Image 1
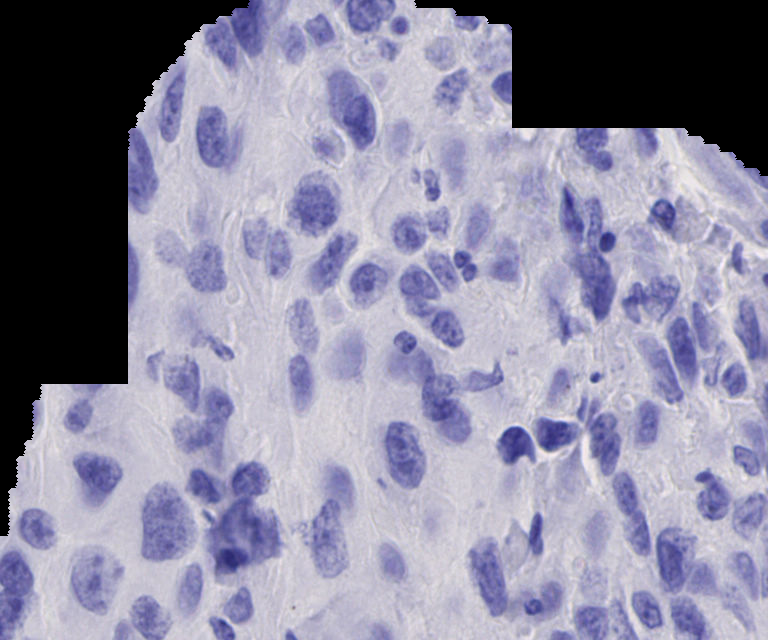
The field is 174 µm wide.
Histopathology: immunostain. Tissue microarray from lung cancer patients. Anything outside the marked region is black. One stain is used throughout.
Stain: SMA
Tissue: tumor
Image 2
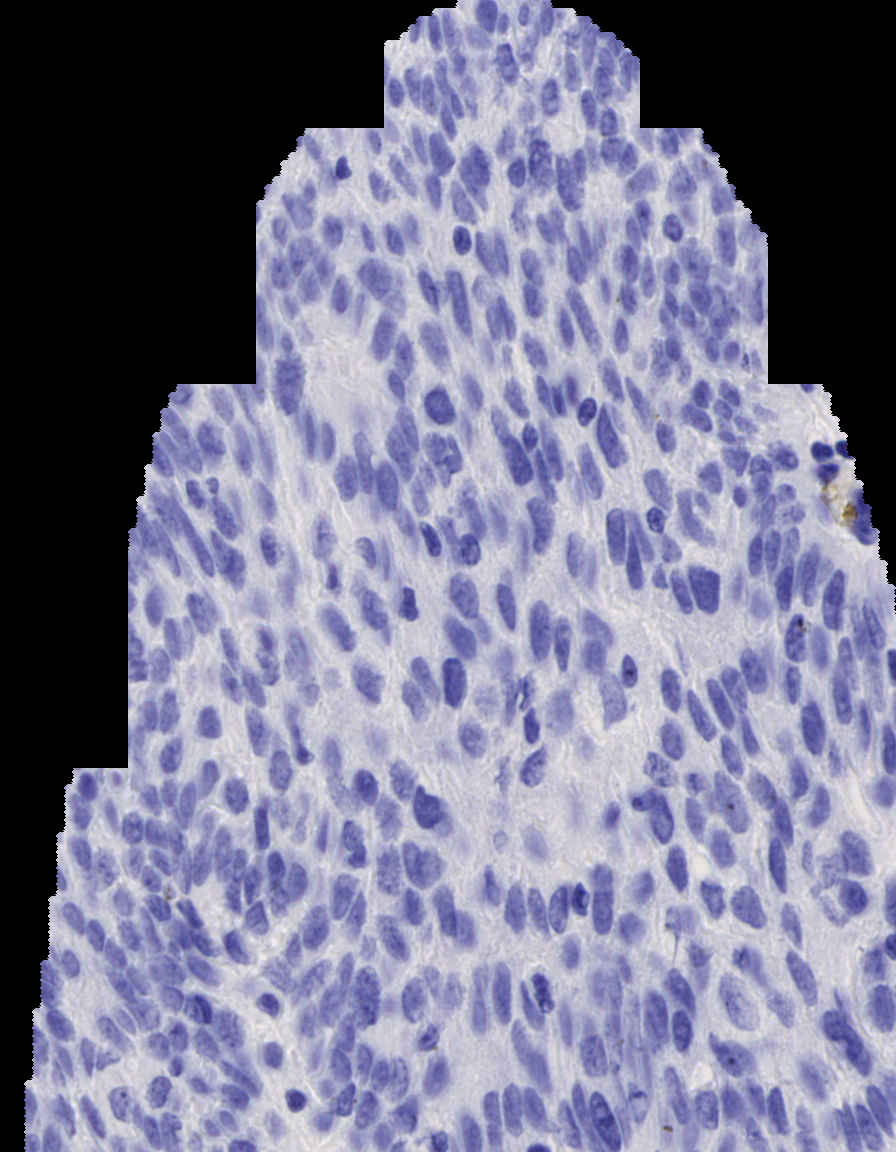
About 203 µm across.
Tissue: tumor